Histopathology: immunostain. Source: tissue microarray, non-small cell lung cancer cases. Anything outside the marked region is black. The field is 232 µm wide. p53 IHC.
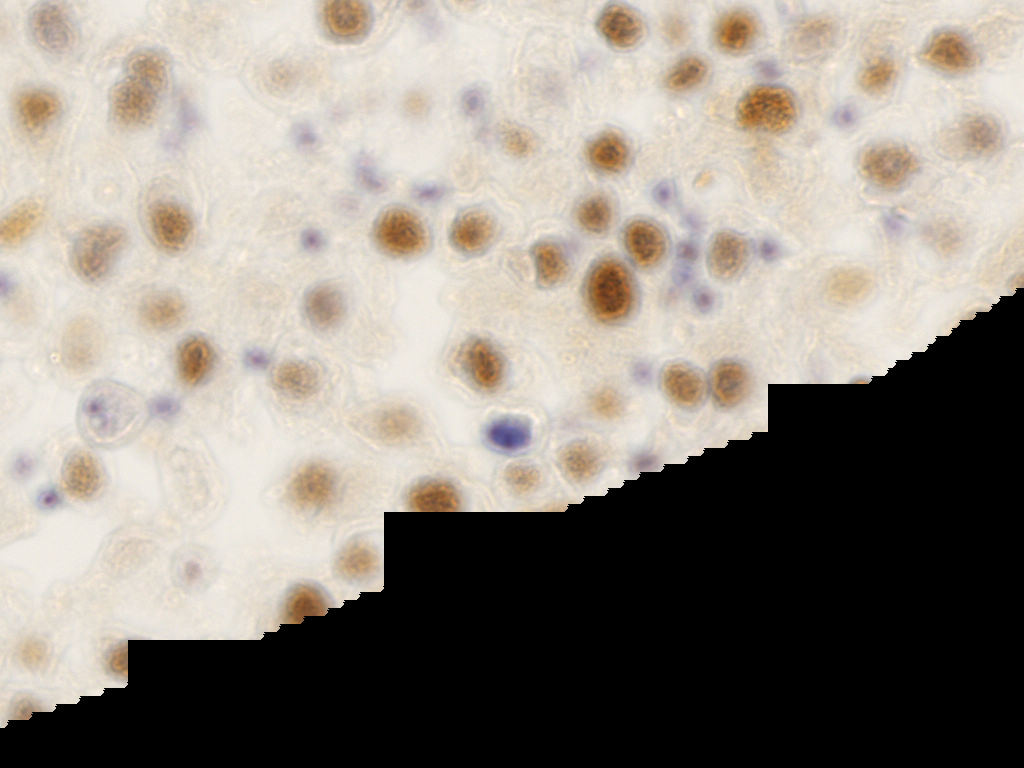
Tissue type: tumor.